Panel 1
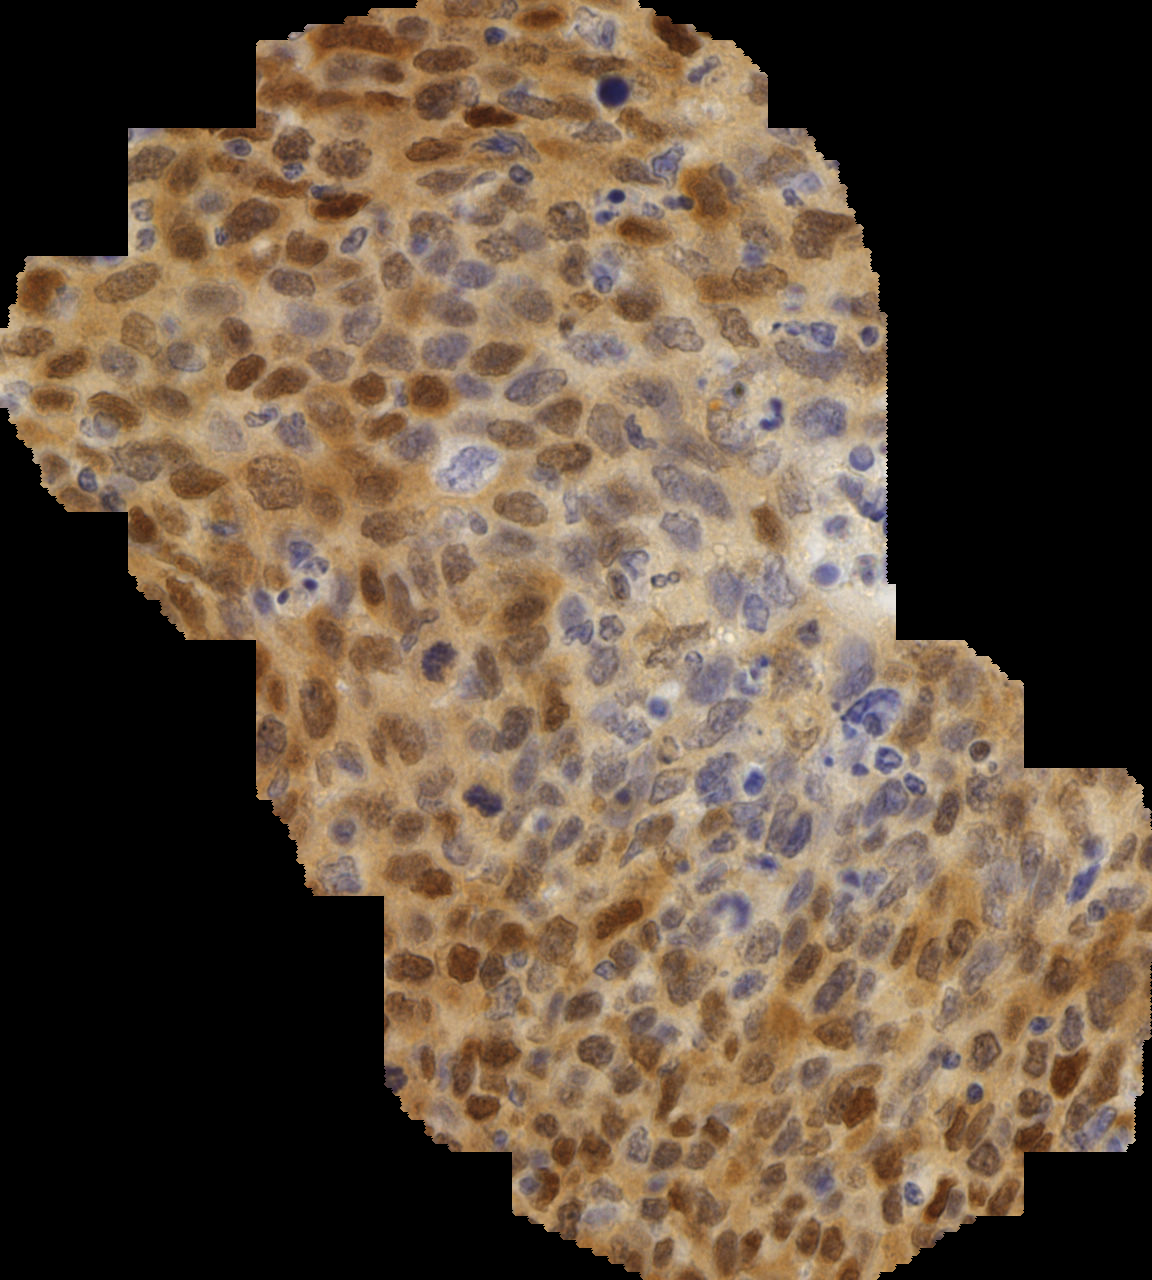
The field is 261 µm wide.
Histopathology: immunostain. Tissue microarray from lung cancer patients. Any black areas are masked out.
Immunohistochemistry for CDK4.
Predominantly tumor.
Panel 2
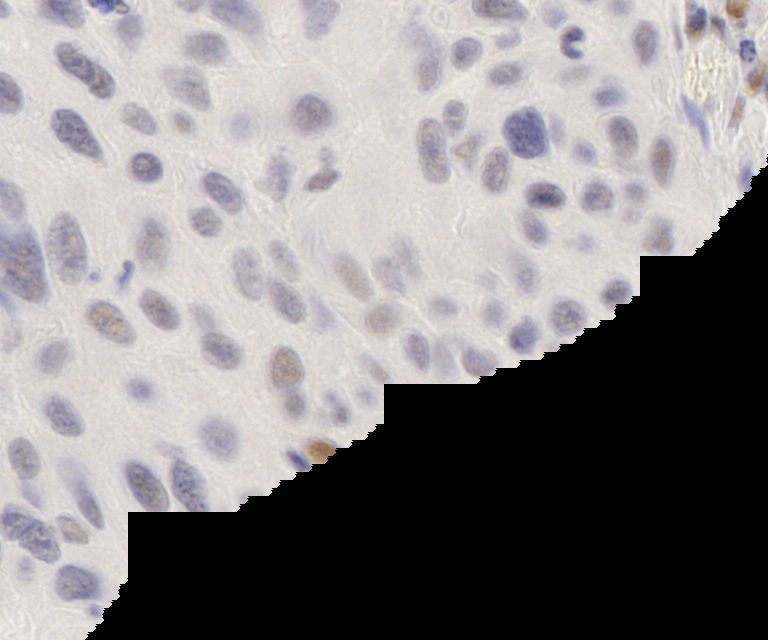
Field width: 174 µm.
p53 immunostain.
The region was marked as tumor.
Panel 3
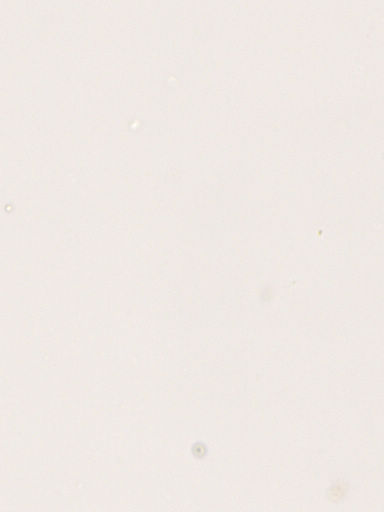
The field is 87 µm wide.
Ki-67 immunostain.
Background.
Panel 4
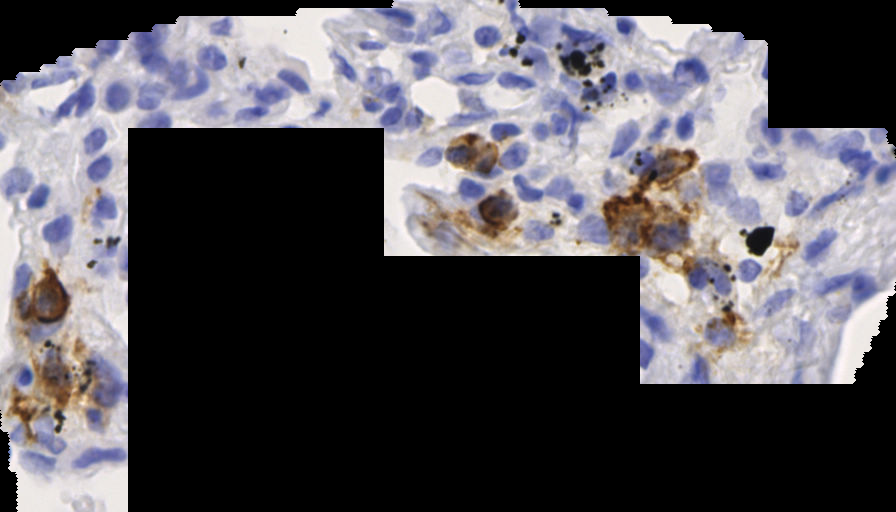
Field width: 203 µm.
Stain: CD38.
The region was marked as alveolar tissue.